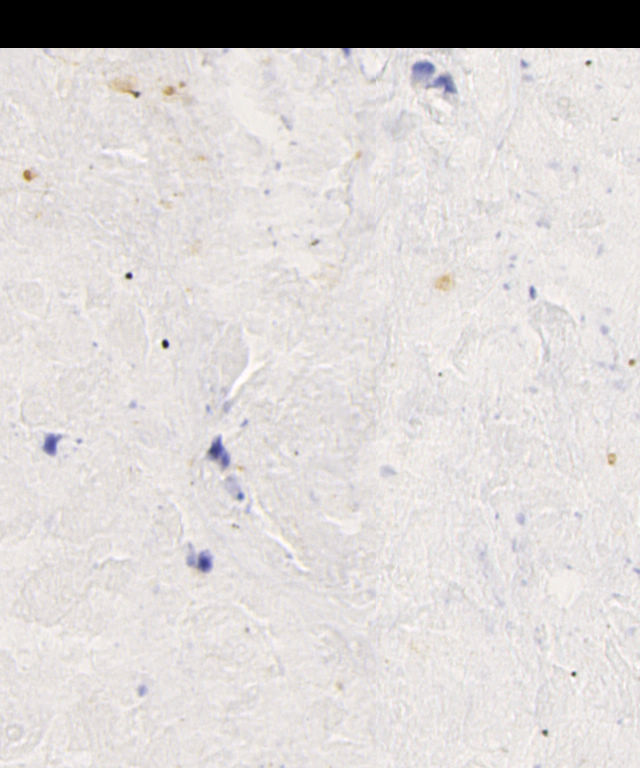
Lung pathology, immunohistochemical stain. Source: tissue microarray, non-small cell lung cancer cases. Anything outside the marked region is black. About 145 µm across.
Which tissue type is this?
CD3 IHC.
Necrosis.